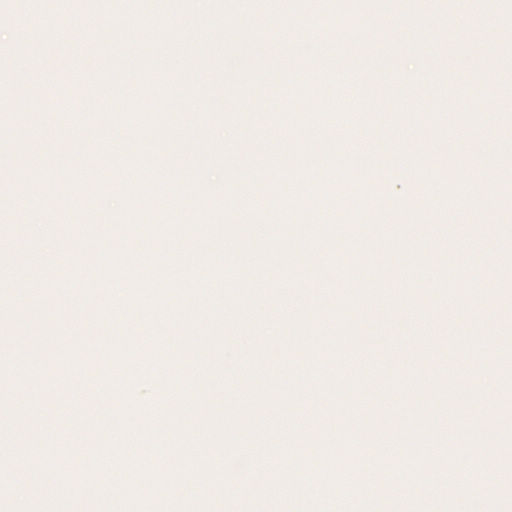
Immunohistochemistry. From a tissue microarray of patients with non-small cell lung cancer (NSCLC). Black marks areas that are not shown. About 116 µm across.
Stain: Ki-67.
Background.